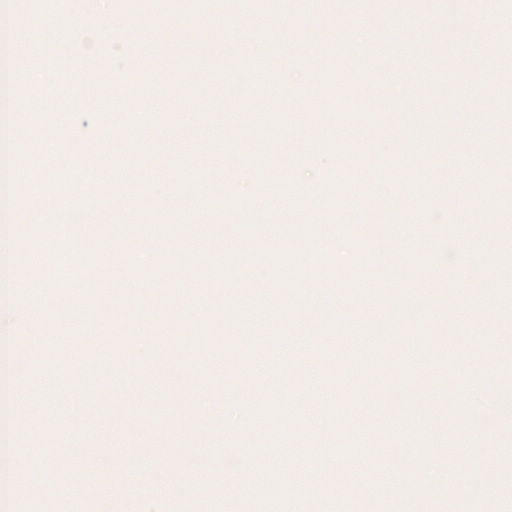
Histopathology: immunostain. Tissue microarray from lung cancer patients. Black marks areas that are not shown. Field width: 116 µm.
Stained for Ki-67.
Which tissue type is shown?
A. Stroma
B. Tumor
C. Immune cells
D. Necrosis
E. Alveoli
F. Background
F. Background